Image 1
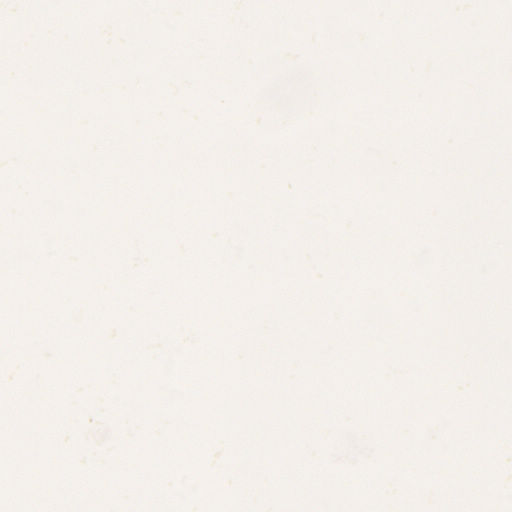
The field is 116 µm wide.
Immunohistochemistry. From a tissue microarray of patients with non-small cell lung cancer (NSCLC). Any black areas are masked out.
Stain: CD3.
Labeled "background".
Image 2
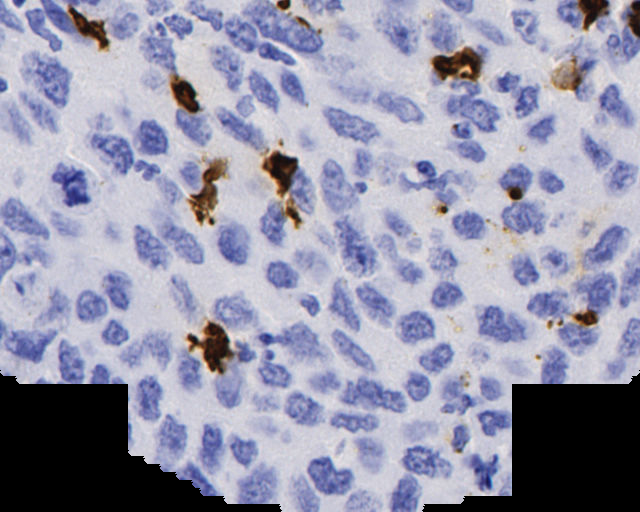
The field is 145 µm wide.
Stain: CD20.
This field shows tumor cells.
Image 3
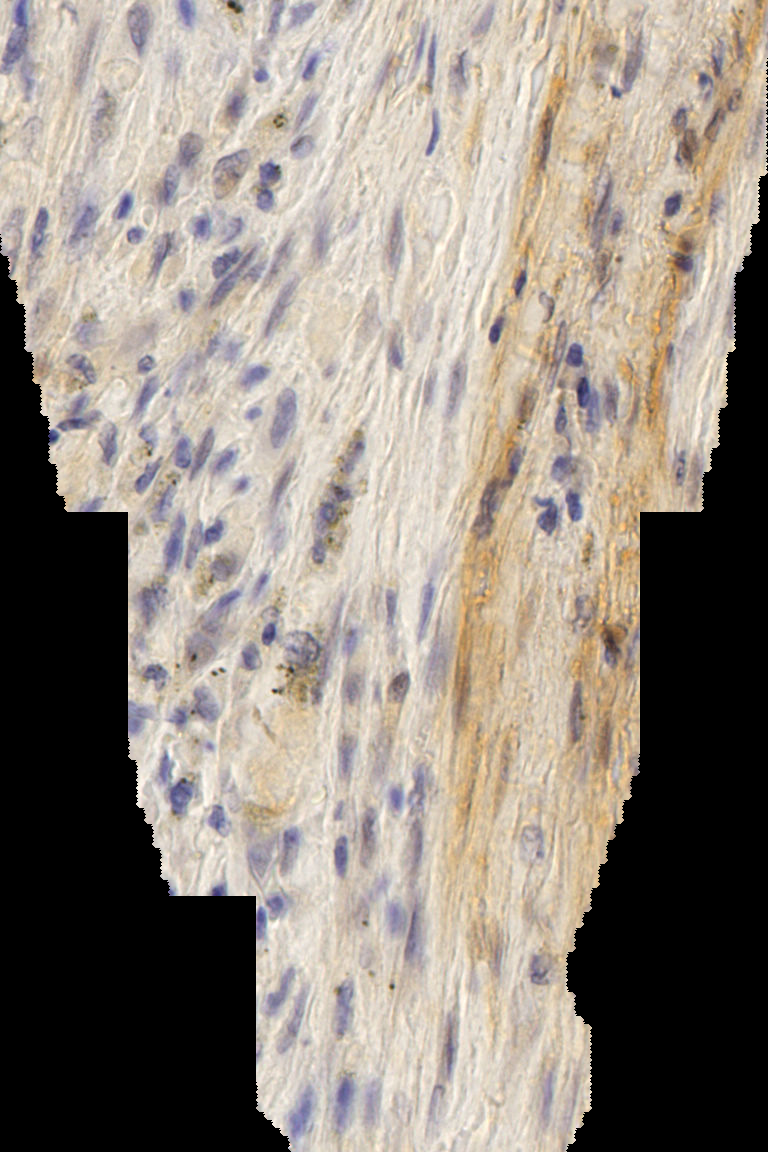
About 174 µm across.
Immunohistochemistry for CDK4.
The region was marked as stroma.
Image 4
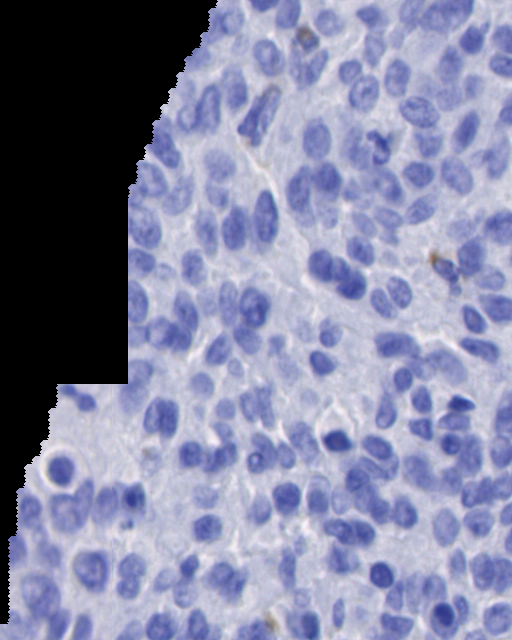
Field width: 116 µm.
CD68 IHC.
Predominantly tumor cells.